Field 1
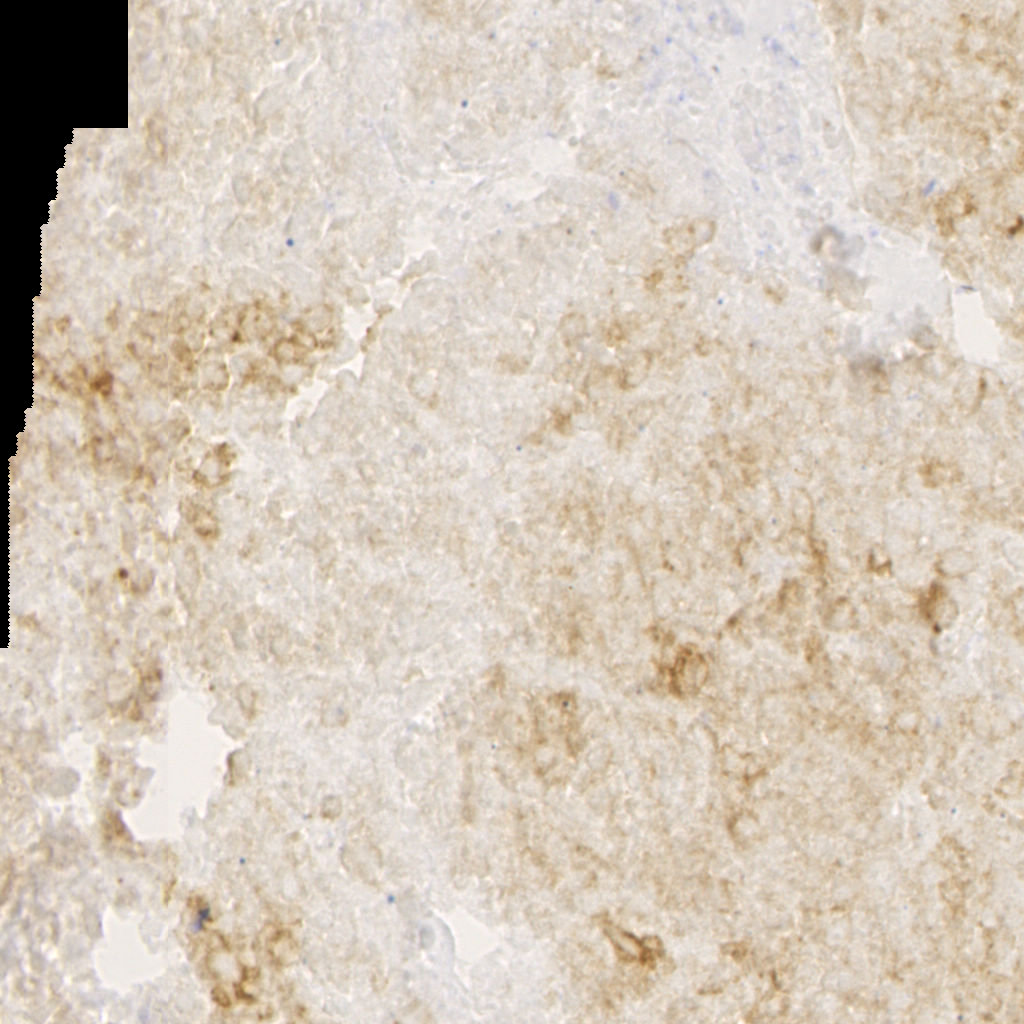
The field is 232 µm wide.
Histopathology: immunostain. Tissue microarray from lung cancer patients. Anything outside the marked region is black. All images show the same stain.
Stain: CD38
Tissue: necrosis
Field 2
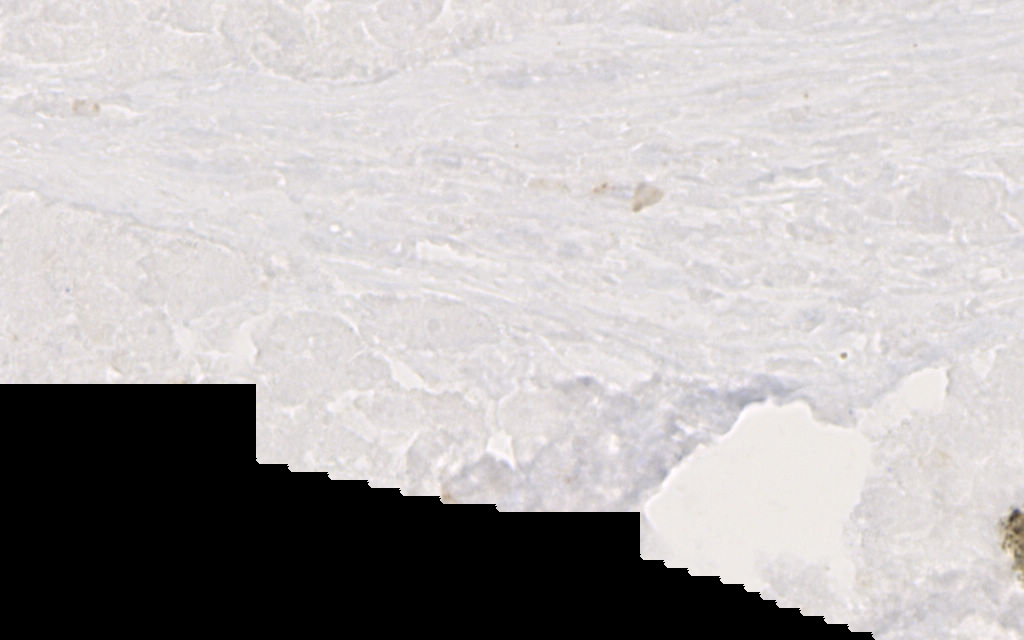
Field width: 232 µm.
Tissue: necrosis